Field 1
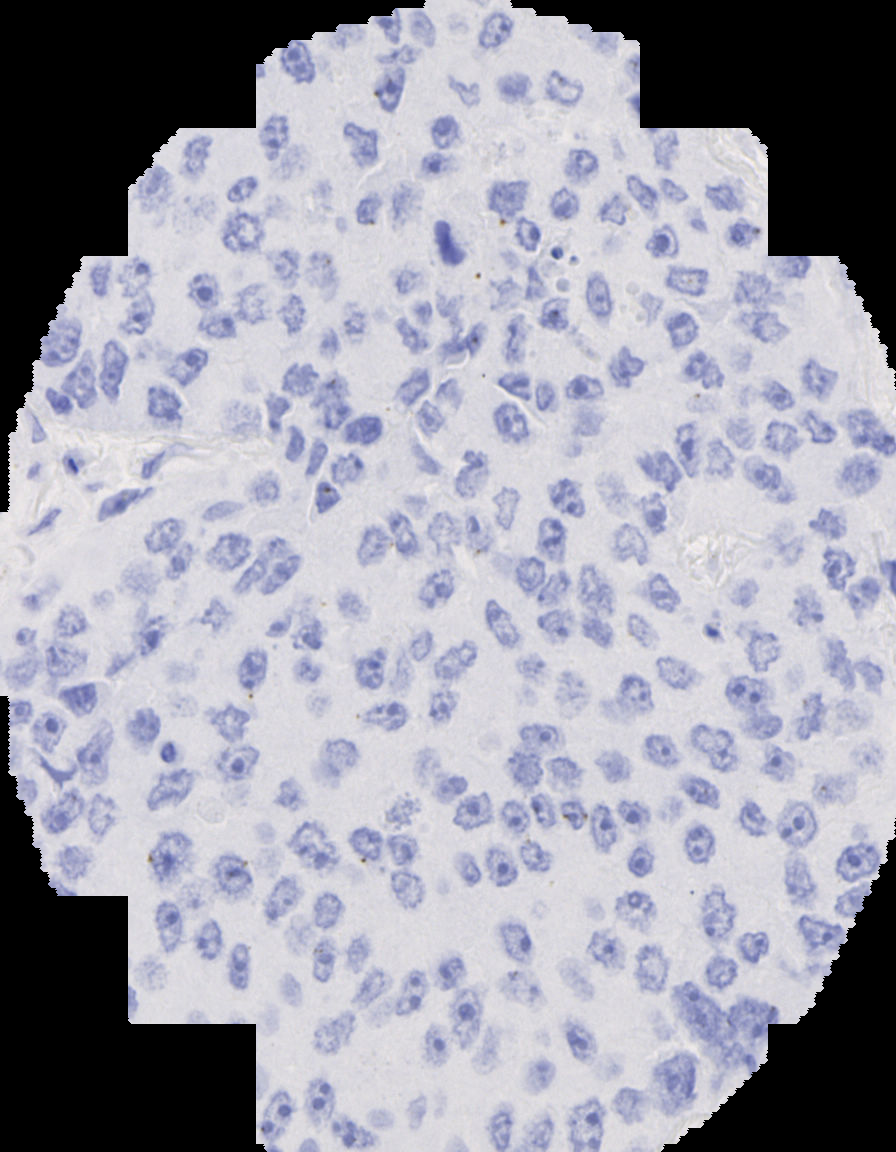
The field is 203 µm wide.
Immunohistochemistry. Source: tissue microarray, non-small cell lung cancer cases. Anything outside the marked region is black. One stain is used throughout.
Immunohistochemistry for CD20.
This field shows tumor cells.
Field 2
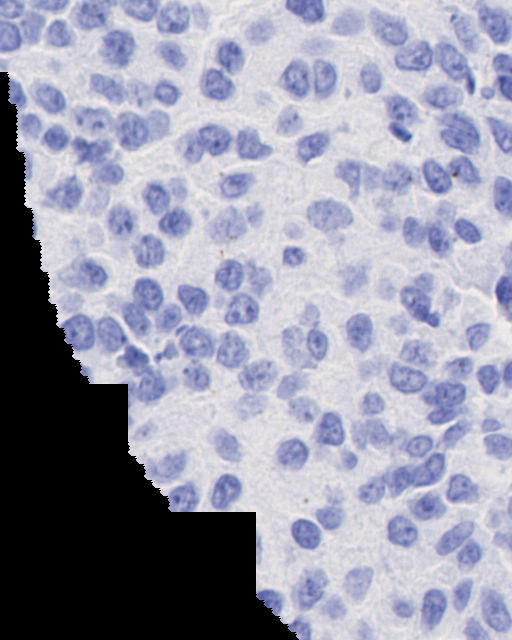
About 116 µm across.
Predominantly tumor cells.
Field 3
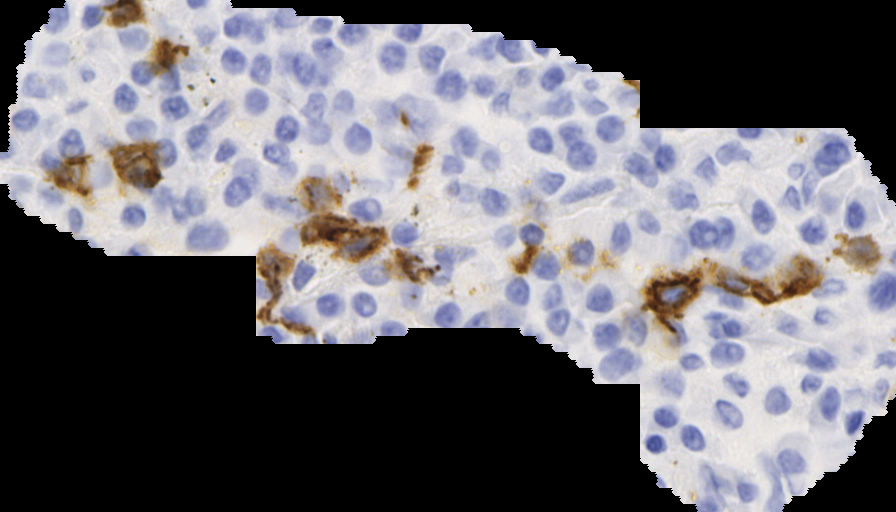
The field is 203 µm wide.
The field consists mainly of immune cells.
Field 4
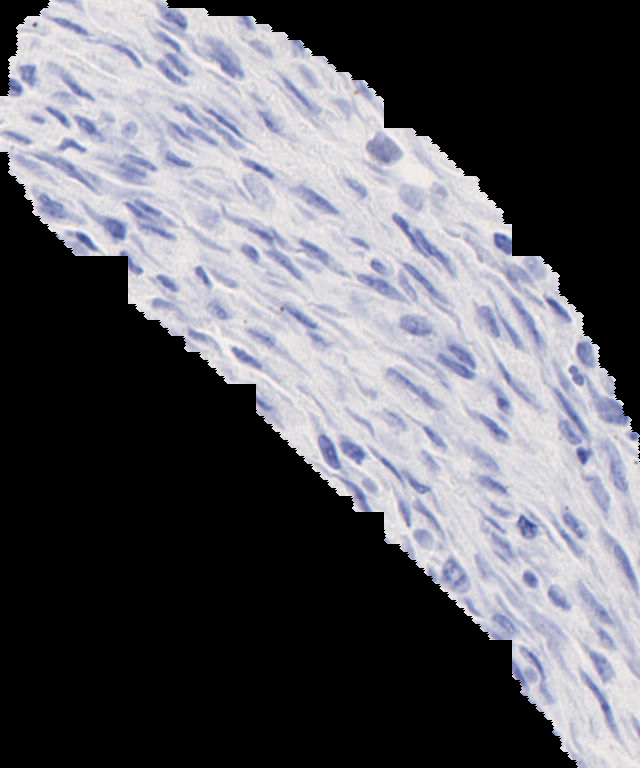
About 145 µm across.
Stromal tissue.